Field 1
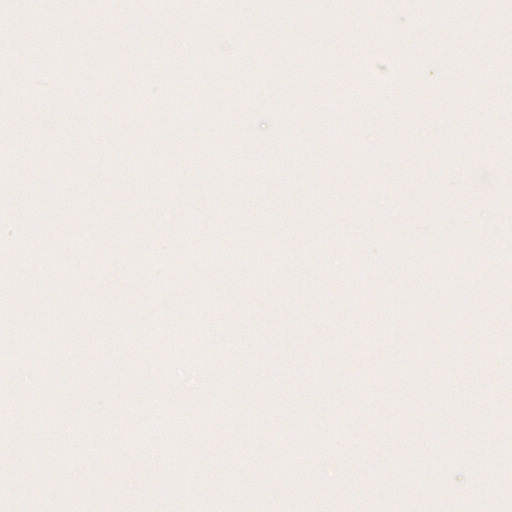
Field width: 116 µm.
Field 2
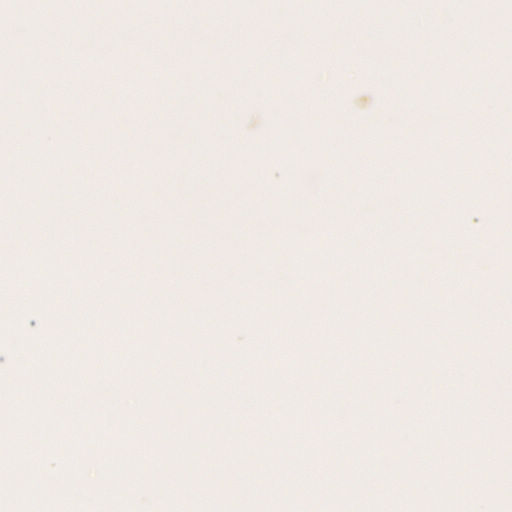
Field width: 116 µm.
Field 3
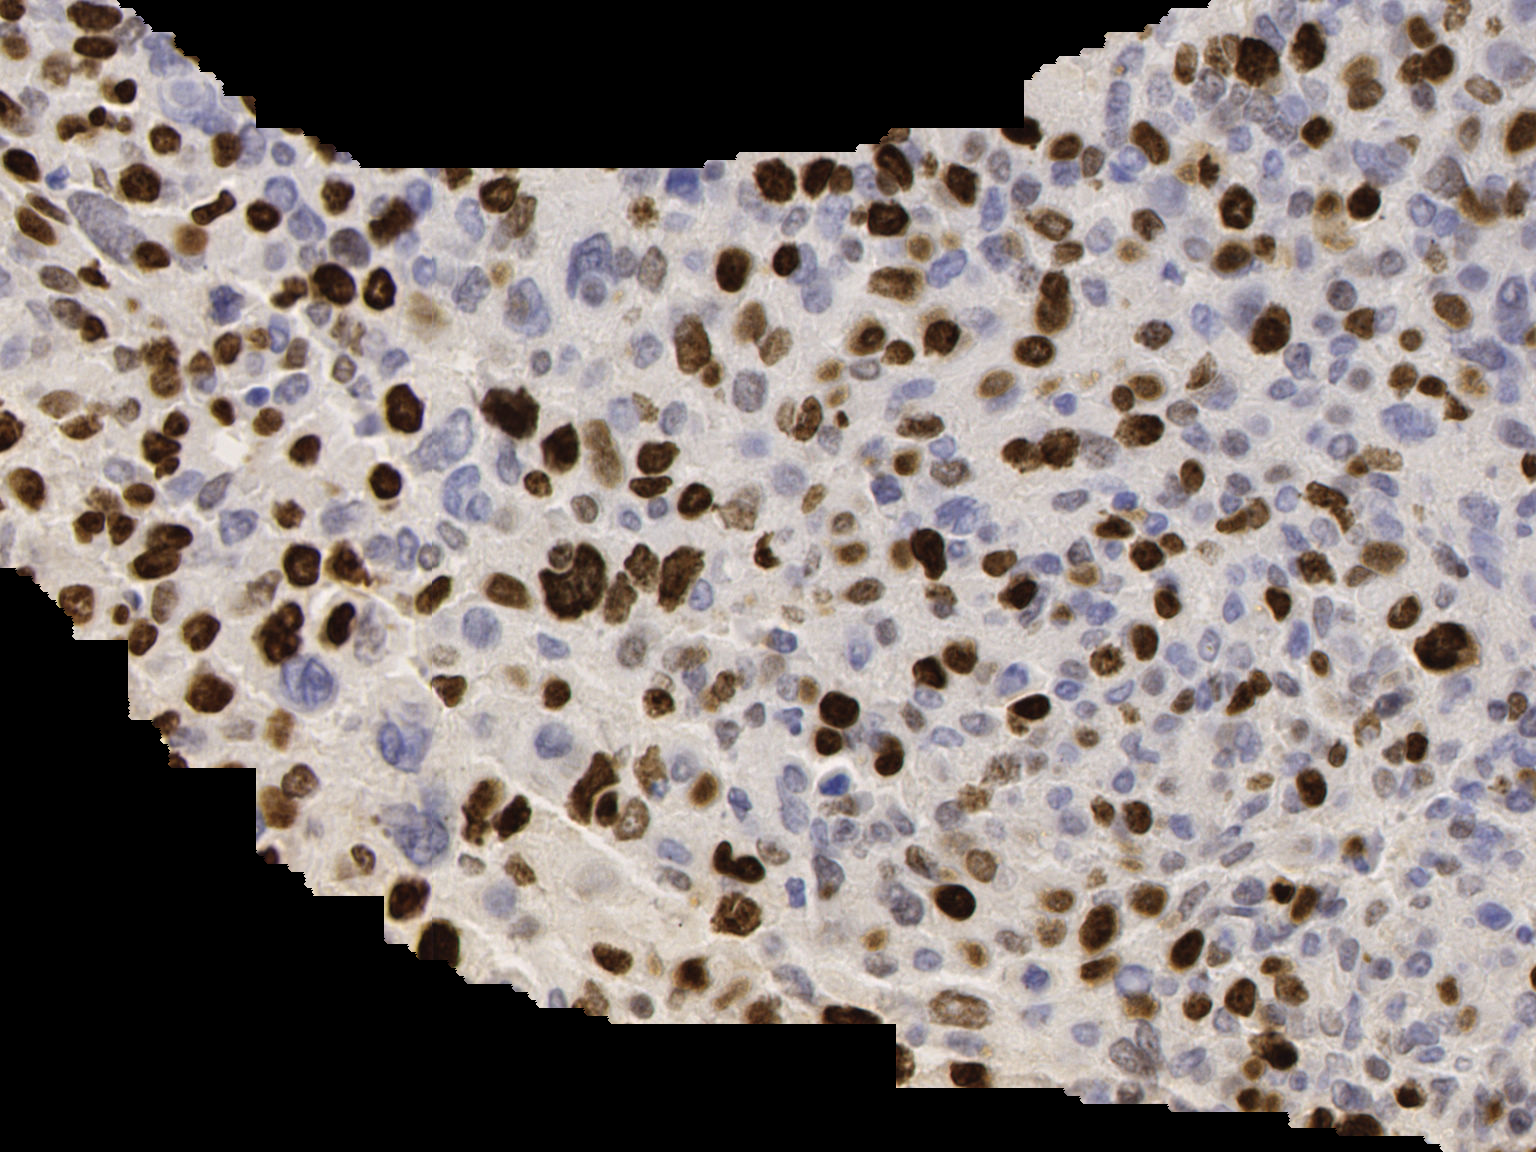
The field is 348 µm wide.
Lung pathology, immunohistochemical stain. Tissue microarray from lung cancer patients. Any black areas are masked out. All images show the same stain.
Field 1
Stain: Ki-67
Tissue: background
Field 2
Tissue: background
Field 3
Tissue: tumor